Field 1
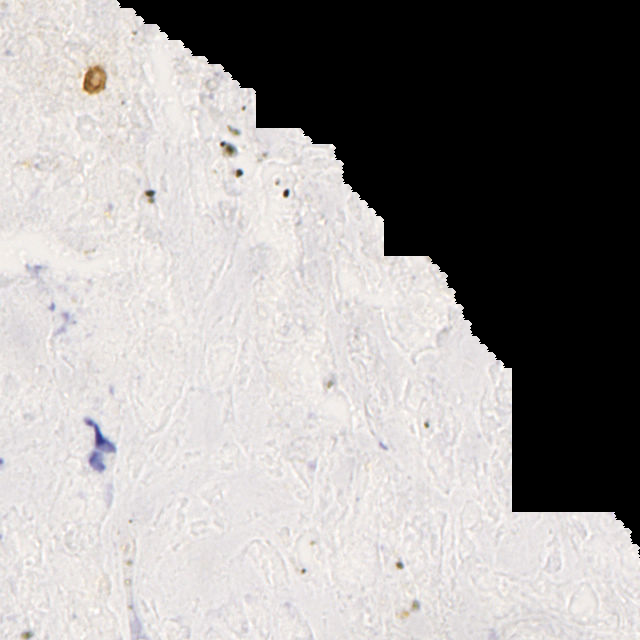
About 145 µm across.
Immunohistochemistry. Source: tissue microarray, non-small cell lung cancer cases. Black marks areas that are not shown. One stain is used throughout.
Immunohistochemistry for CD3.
This field shows necrosis.
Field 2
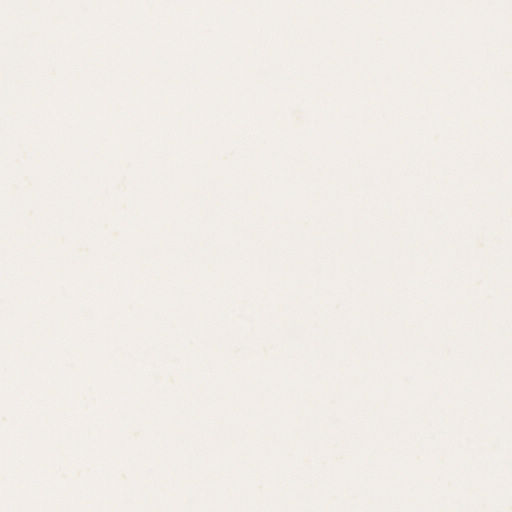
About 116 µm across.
Labeled "background".
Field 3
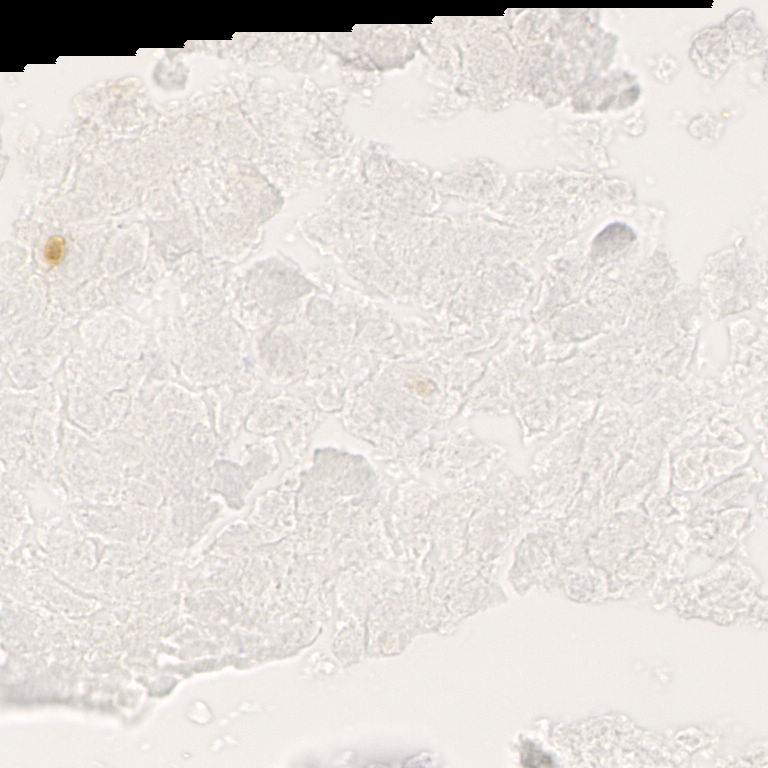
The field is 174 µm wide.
Predominantly necrosis.
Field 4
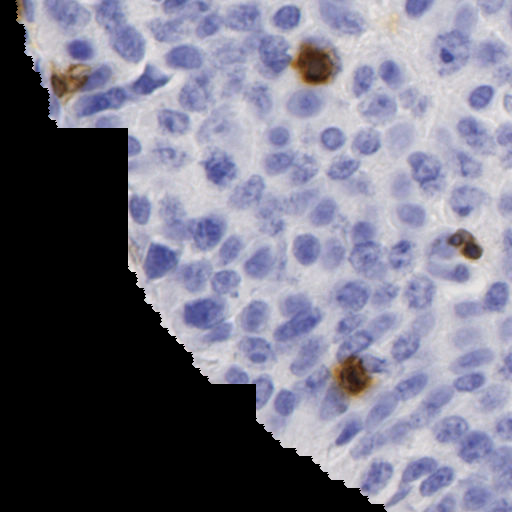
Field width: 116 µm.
The field consists mainly of tumor.
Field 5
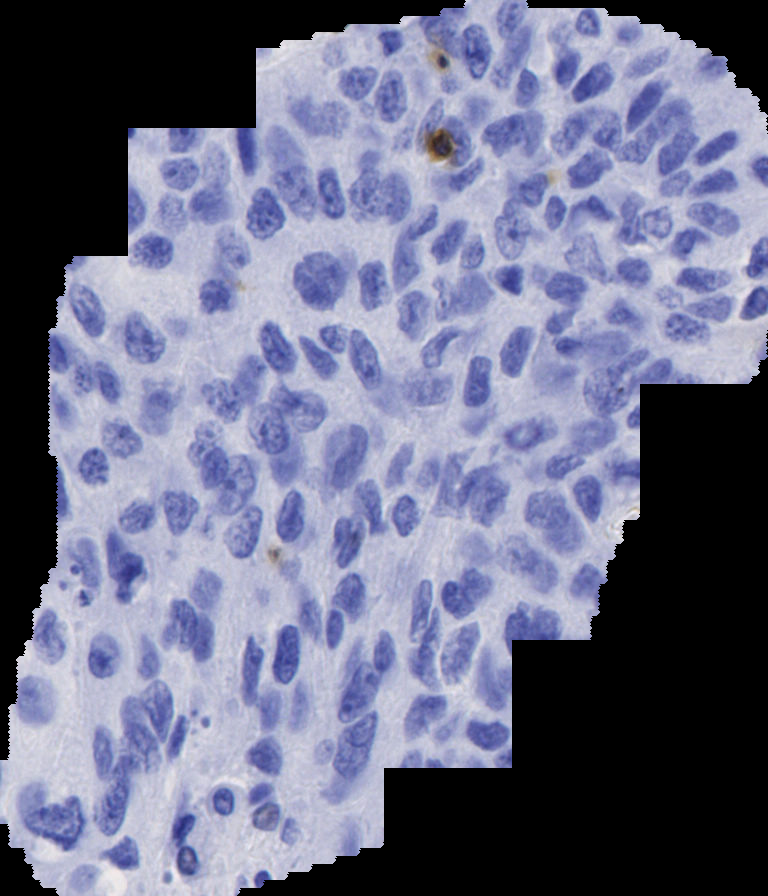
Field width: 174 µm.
The region was marked as tumor.
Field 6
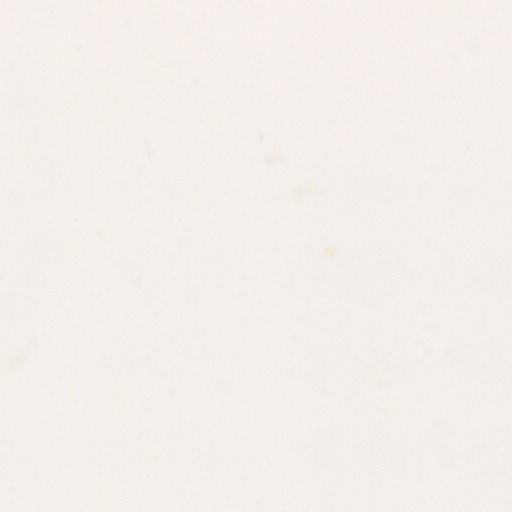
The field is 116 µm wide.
Background.